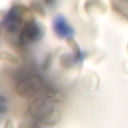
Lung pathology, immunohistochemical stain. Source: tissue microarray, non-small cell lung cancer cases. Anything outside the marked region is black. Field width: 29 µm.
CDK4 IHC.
Predominantly alveolar tissue.